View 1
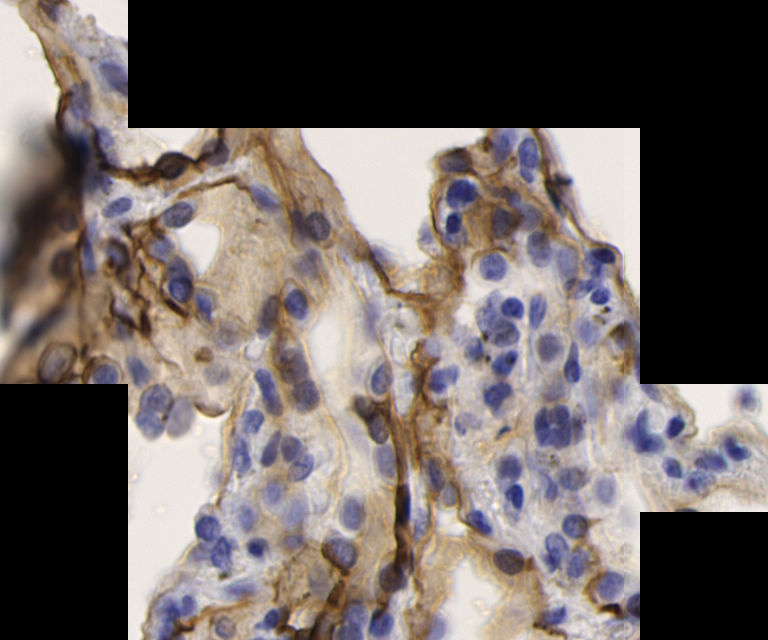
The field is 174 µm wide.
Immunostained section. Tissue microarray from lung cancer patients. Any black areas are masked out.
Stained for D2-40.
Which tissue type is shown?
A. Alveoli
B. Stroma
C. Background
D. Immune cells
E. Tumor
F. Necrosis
A. Alveoli
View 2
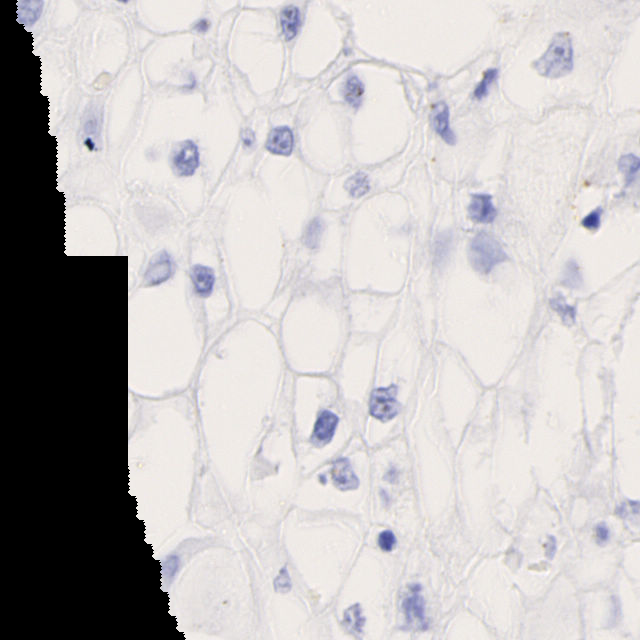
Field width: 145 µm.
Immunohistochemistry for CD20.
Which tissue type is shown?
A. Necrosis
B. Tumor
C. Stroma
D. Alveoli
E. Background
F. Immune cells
B. Tumor